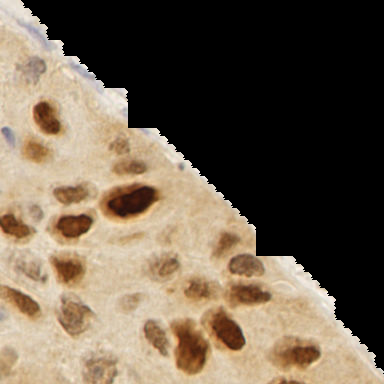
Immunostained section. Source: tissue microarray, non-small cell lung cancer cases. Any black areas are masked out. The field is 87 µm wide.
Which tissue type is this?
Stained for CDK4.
Tumor.